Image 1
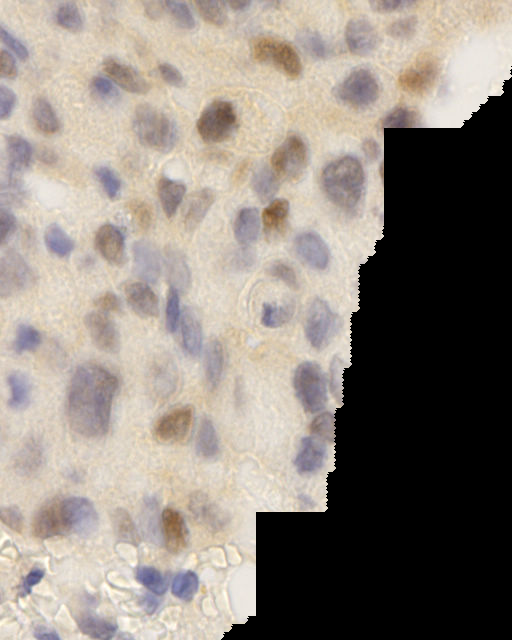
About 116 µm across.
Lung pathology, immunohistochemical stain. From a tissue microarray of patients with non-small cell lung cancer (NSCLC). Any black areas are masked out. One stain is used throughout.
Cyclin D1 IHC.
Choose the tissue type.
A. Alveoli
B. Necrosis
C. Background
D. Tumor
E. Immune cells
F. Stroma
D. Tumor
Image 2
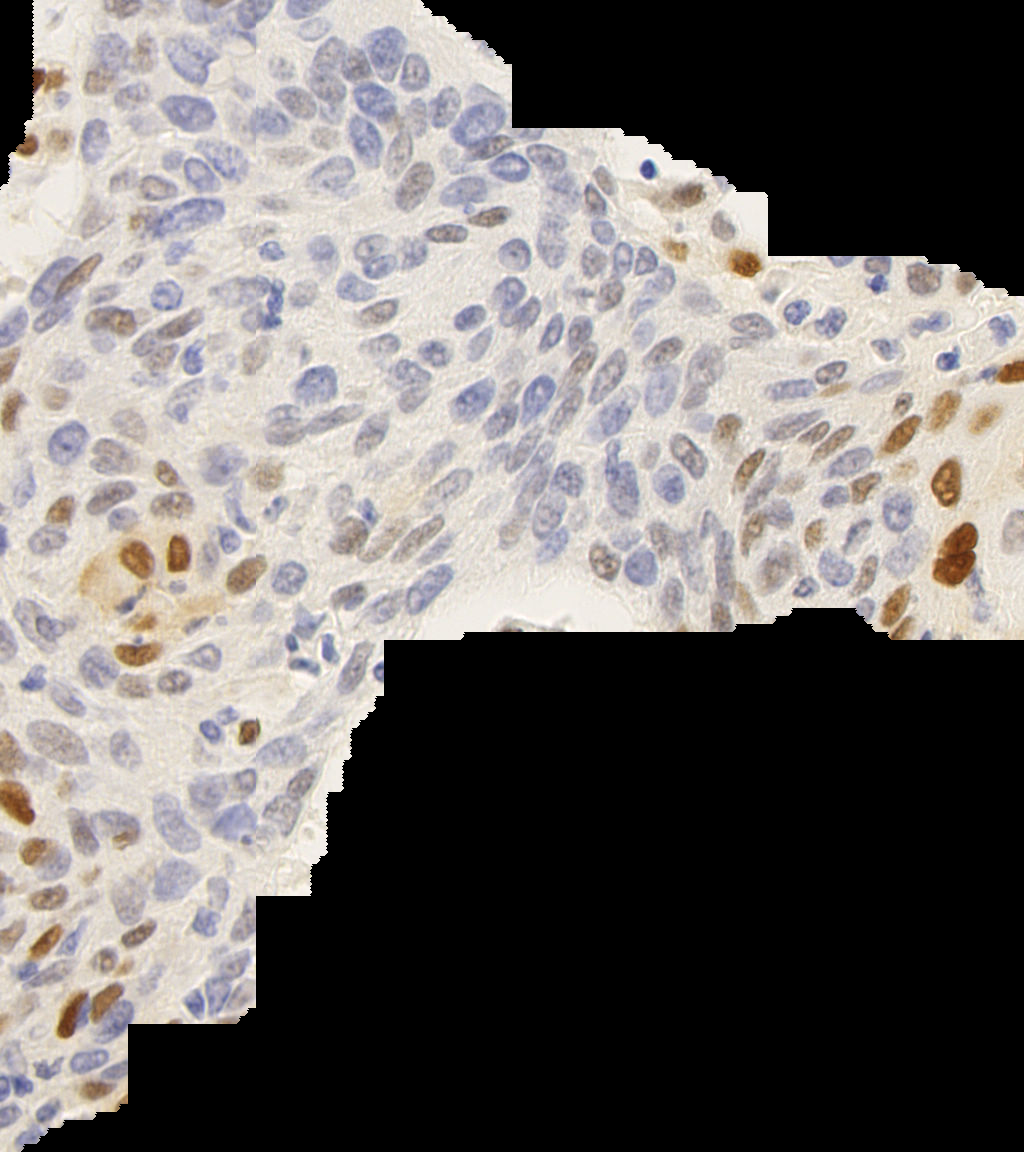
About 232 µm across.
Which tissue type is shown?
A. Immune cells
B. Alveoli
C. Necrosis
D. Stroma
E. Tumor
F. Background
E. Tumor